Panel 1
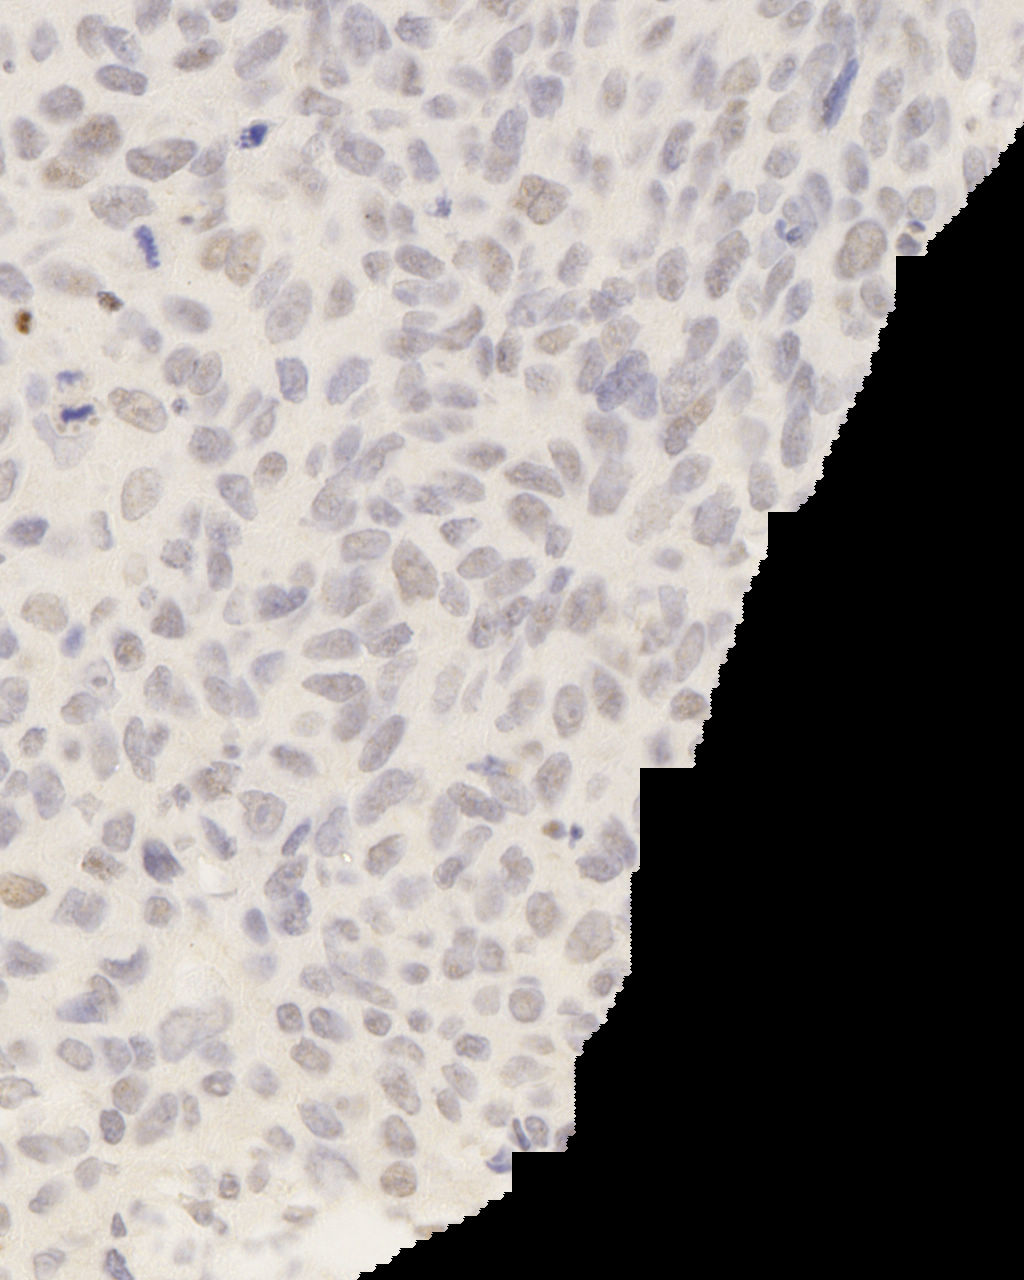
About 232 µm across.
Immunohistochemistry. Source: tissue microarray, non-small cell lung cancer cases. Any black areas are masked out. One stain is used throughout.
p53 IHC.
The region was marked as tumor.
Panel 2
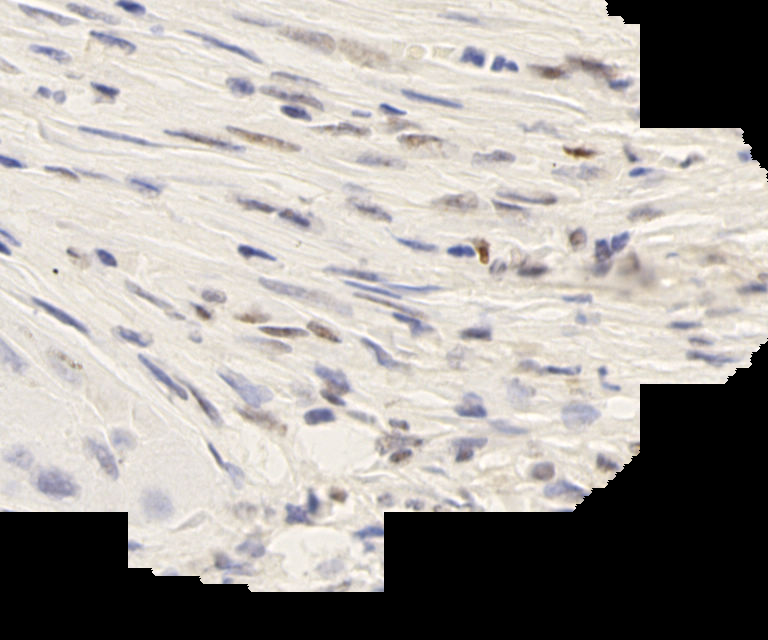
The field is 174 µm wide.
Predominantly stroma.